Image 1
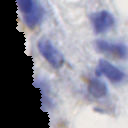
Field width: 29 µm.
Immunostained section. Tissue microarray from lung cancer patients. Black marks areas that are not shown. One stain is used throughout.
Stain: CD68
Tissue: alveoli
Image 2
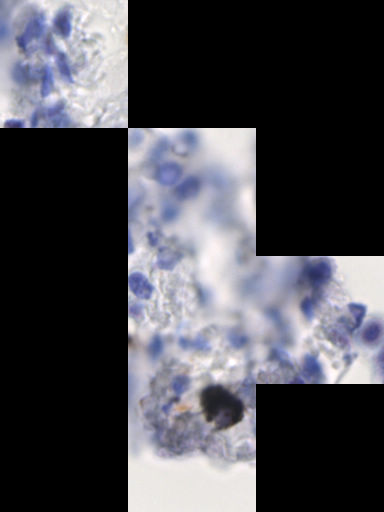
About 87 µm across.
Tissue: alveoli